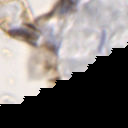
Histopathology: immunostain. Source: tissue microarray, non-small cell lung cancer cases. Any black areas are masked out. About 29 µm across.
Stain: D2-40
Tissue: alveoli